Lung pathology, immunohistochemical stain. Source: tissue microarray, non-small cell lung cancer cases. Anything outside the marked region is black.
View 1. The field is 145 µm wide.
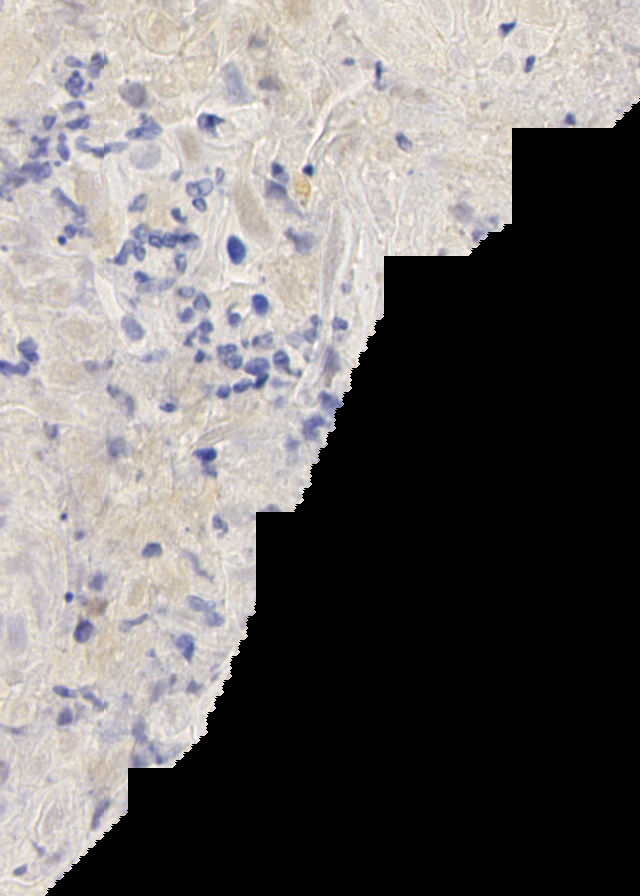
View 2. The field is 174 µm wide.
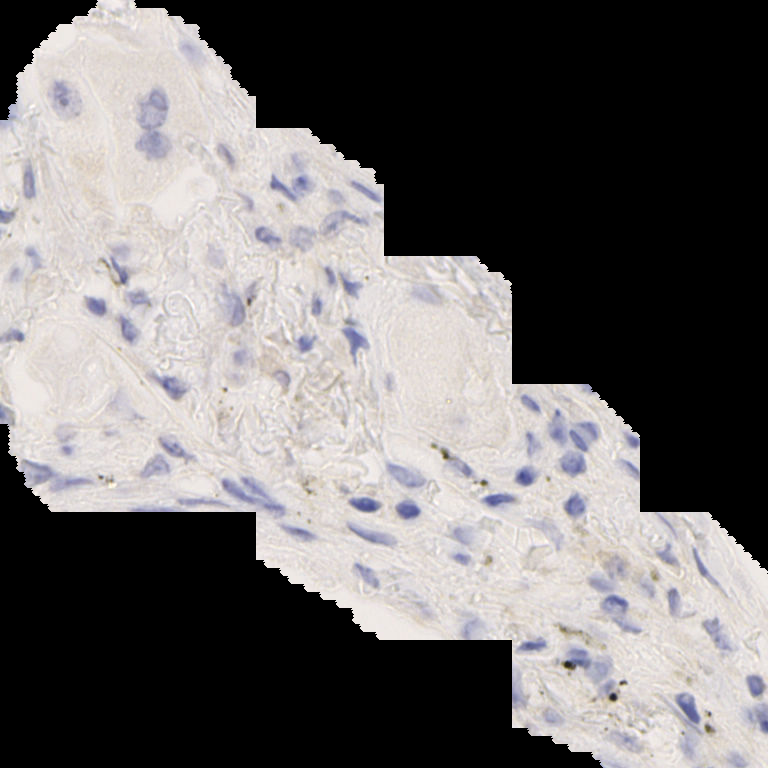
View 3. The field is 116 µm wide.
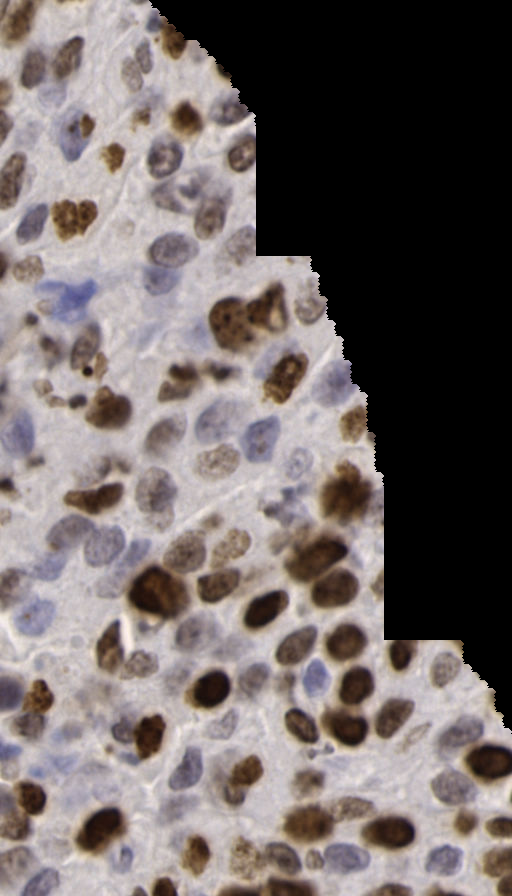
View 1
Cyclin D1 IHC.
{"tissue": "necrosis"}
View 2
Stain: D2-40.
{"tissue": "stroma"}
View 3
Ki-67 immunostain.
{"tissue": "tumor"}